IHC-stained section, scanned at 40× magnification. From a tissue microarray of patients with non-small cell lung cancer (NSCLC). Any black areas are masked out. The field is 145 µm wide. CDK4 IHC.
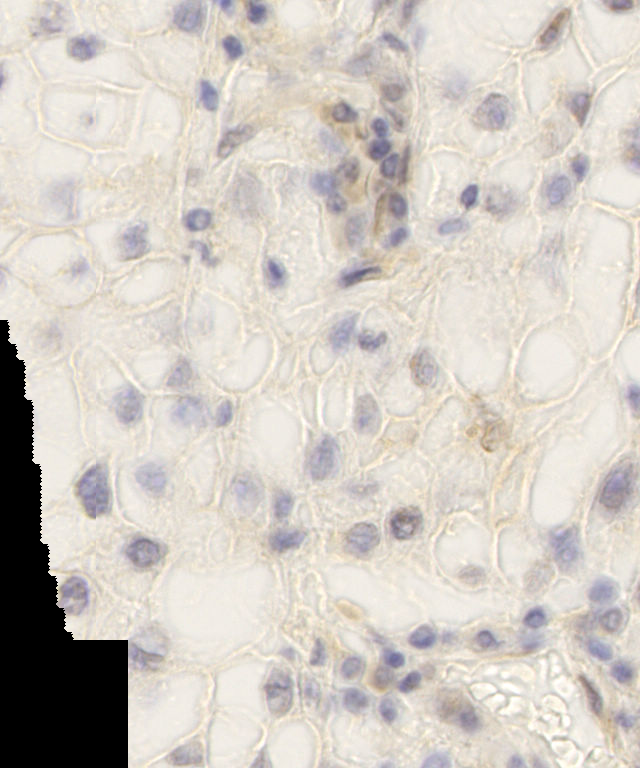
Tissue: tumor